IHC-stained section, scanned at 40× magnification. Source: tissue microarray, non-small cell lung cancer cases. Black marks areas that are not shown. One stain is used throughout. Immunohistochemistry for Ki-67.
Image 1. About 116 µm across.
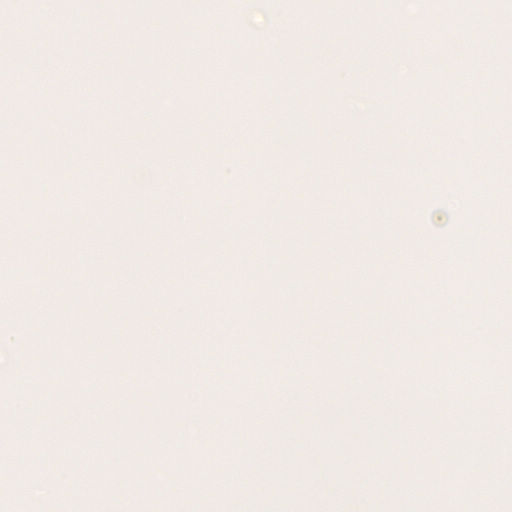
Labeled "background".
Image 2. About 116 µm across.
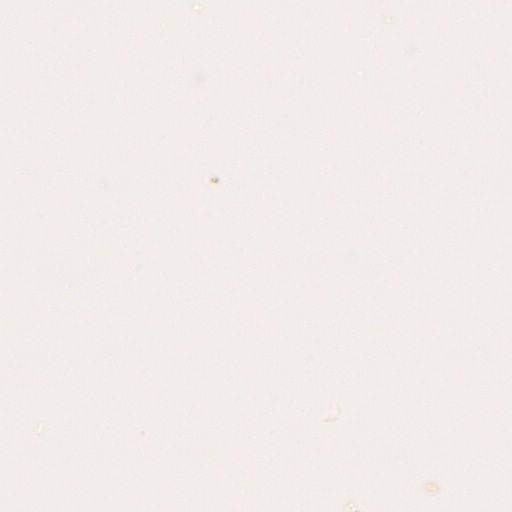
Background.
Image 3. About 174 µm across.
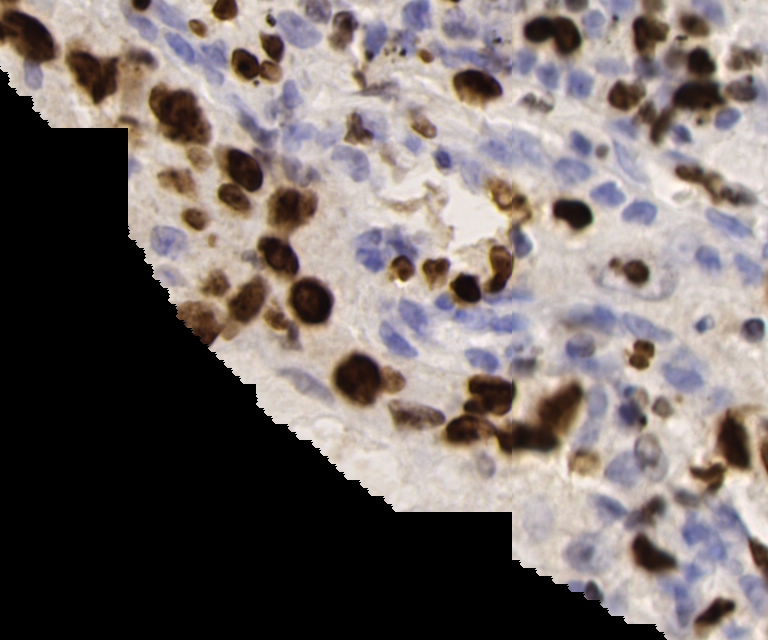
This field shows tumor.
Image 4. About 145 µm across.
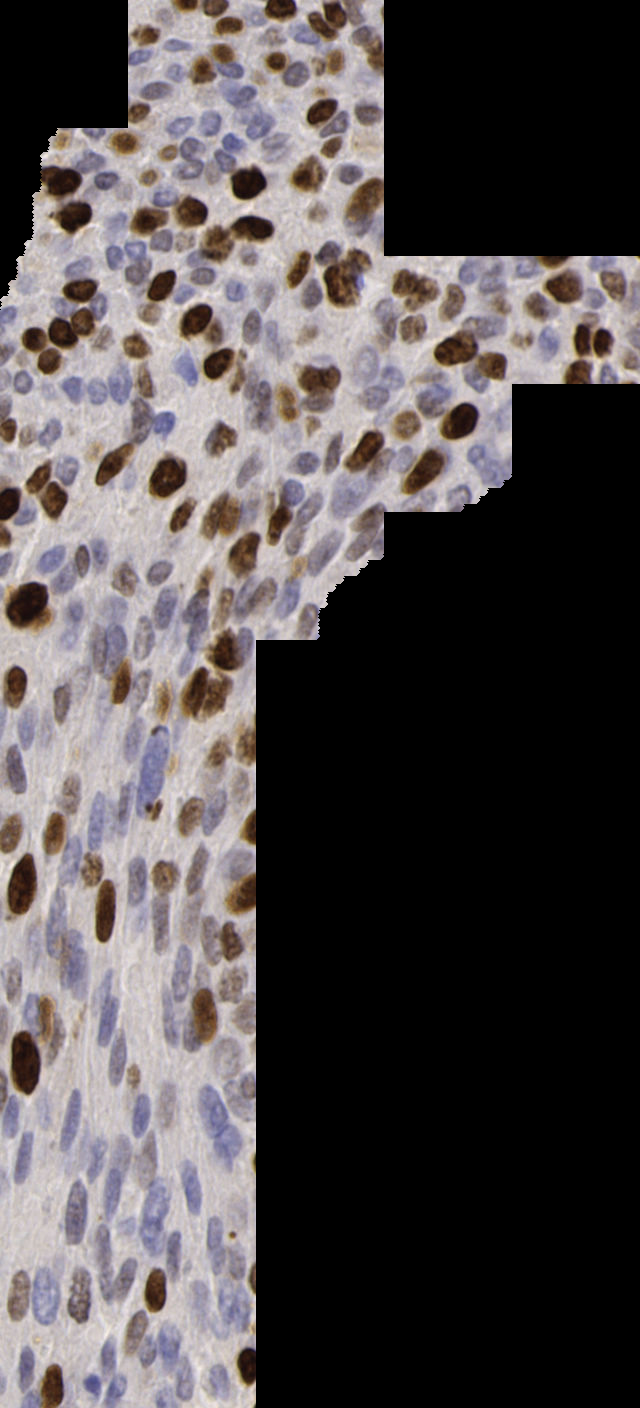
This field shows tumor.